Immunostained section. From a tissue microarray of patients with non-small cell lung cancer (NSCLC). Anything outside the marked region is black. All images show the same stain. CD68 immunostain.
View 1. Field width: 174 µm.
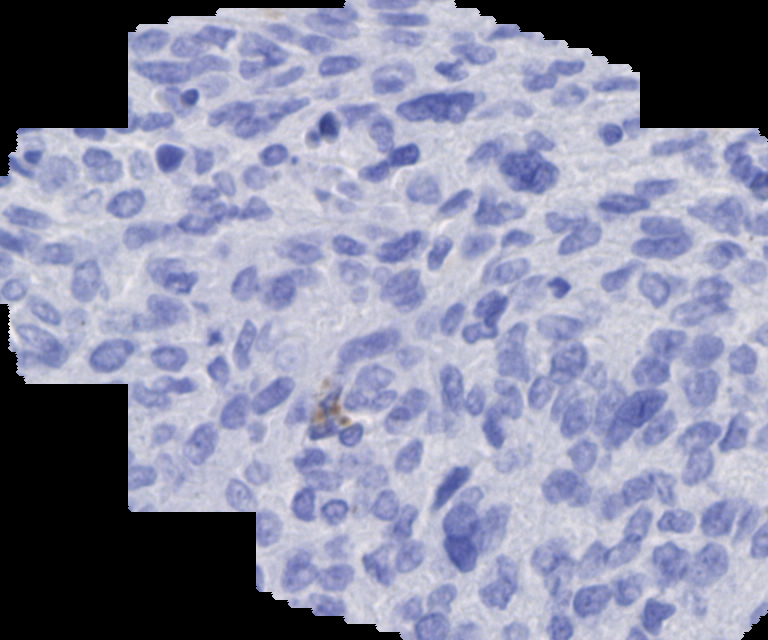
This field shows tumor tissue.
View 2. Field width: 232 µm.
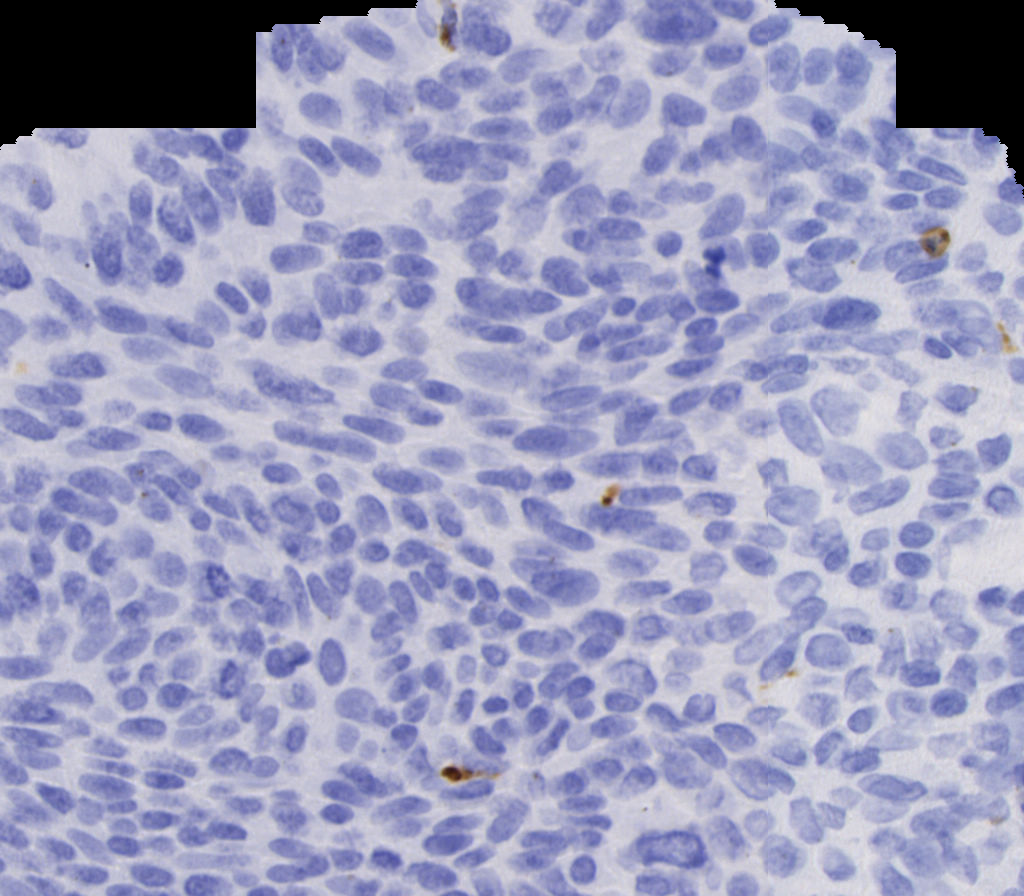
Predominantly tumor tissue.
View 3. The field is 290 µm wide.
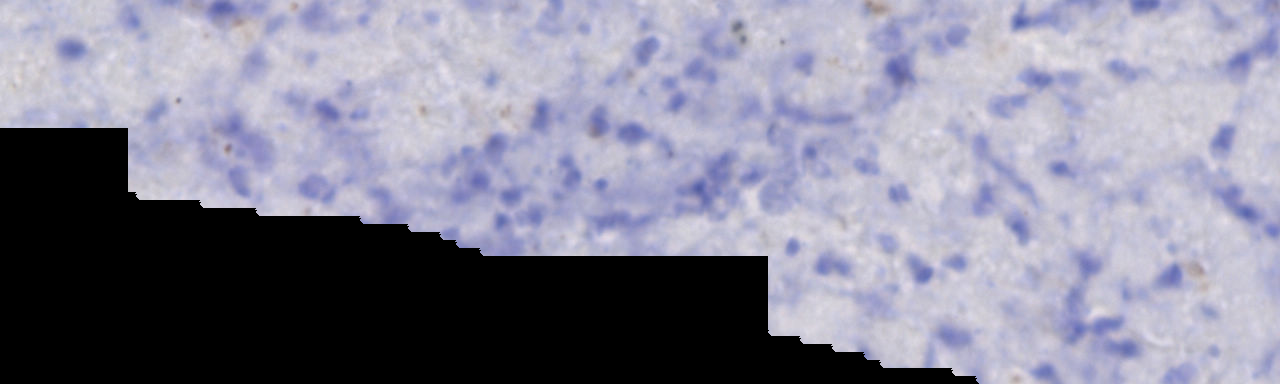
Necrotic tissue.
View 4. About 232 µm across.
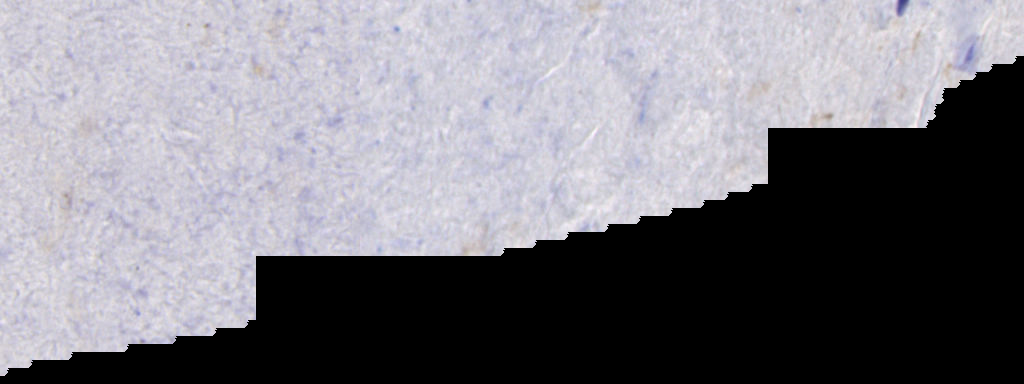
The region was marked as necrotic tissue.
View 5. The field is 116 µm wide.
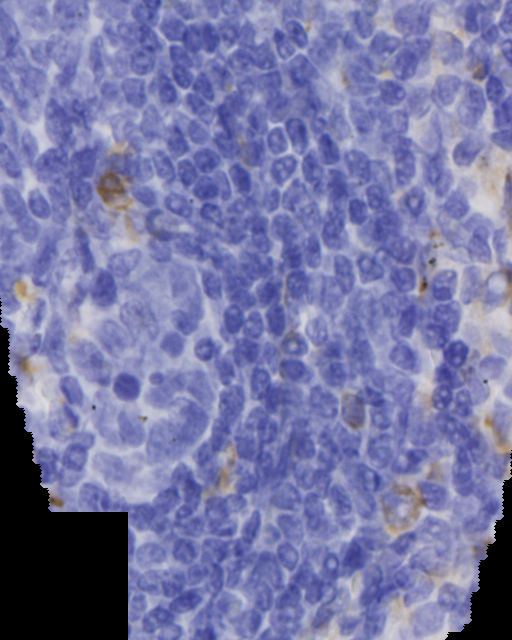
Tissue type: immune cells.